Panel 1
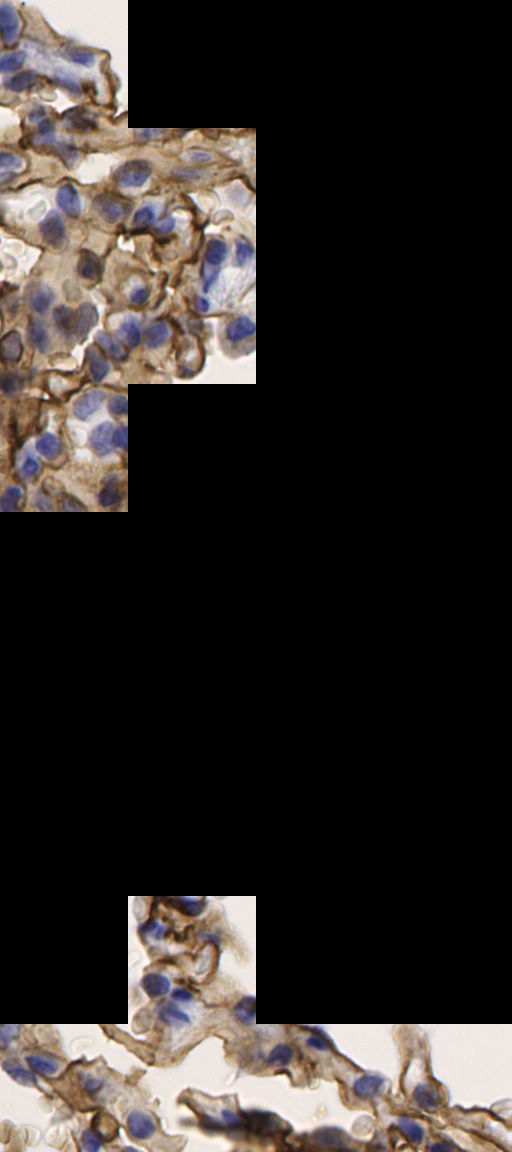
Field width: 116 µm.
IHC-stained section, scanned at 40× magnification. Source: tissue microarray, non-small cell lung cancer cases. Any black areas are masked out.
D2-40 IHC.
{"tissue": "alveoli"}
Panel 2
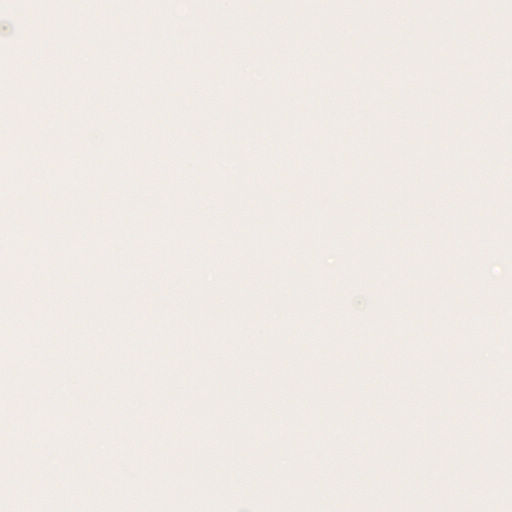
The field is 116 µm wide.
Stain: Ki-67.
{"tissue": "background"}